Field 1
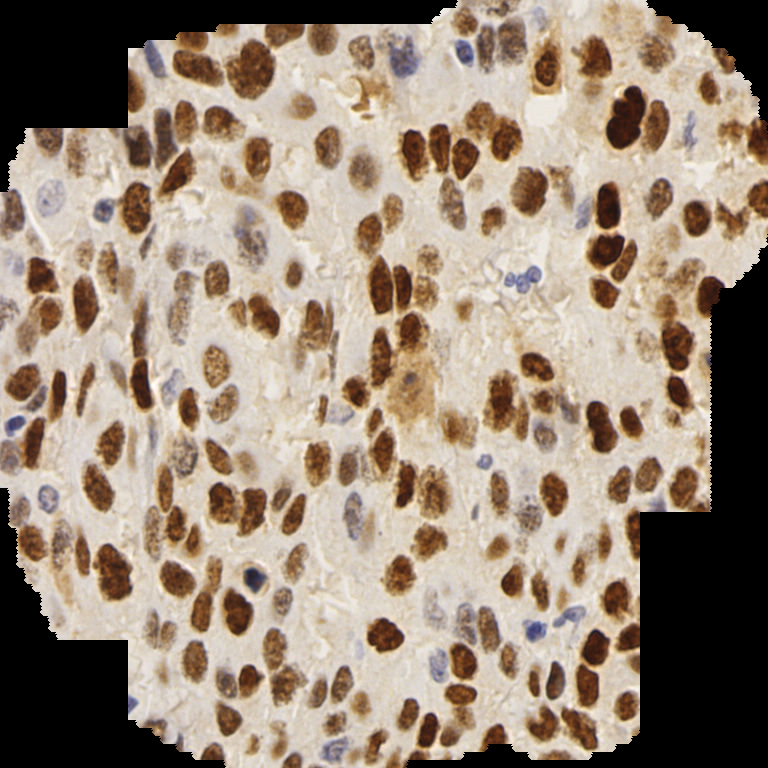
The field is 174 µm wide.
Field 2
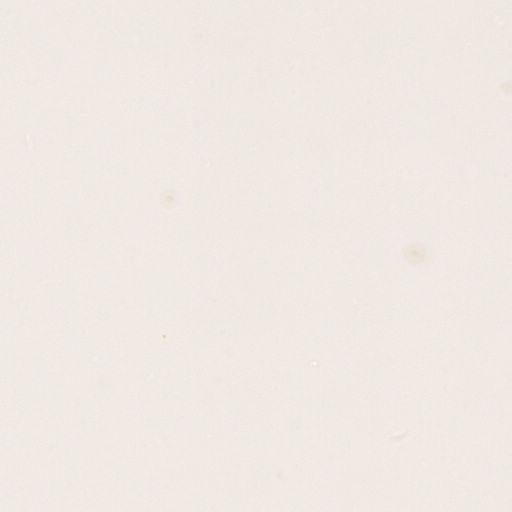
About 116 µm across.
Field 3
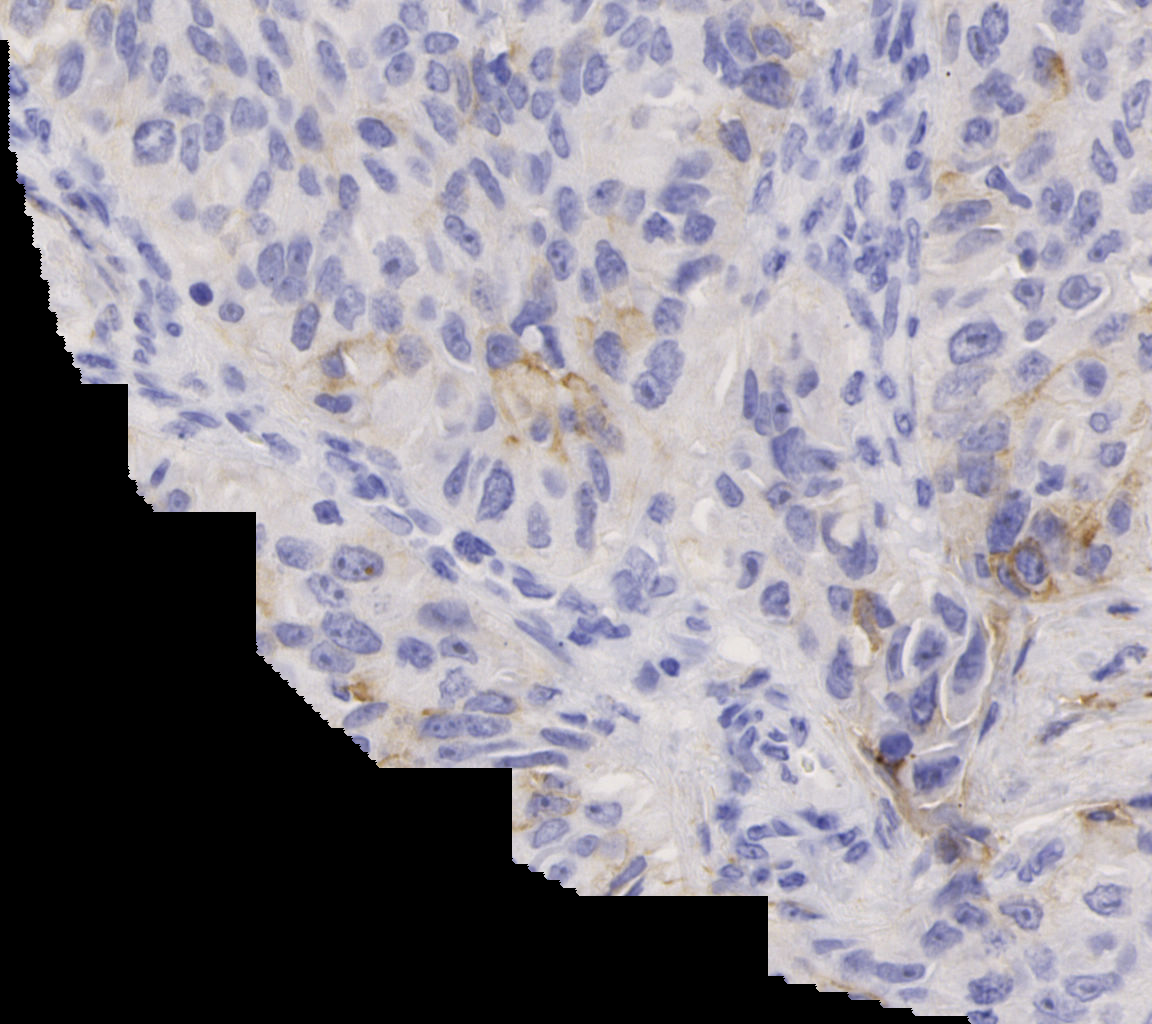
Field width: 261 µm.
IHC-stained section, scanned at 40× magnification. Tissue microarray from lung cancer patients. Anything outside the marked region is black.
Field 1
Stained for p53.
Predominantly tumor tissue.
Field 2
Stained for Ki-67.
Tissue type: background.
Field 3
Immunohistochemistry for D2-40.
The field consists mainly of tumor tissue.